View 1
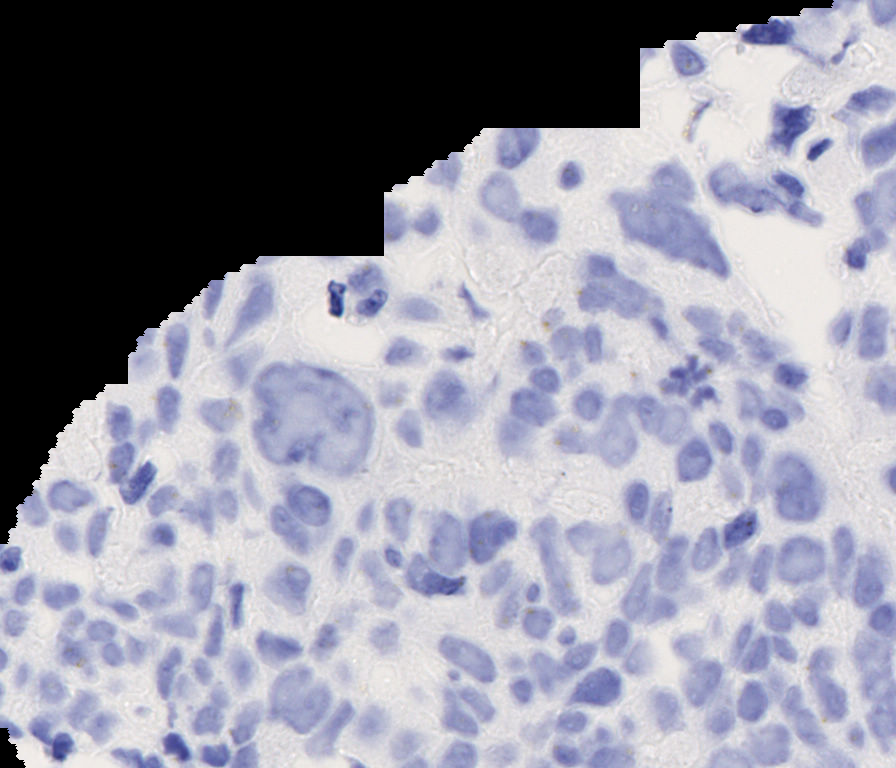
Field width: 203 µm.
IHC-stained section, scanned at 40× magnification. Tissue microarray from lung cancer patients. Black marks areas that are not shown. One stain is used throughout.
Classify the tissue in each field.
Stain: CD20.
Tumor cells.
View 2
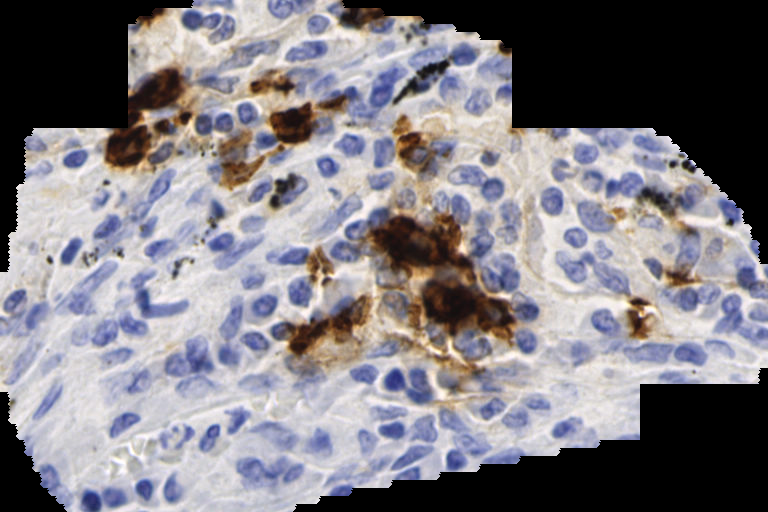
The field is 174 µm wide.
Immune cells.
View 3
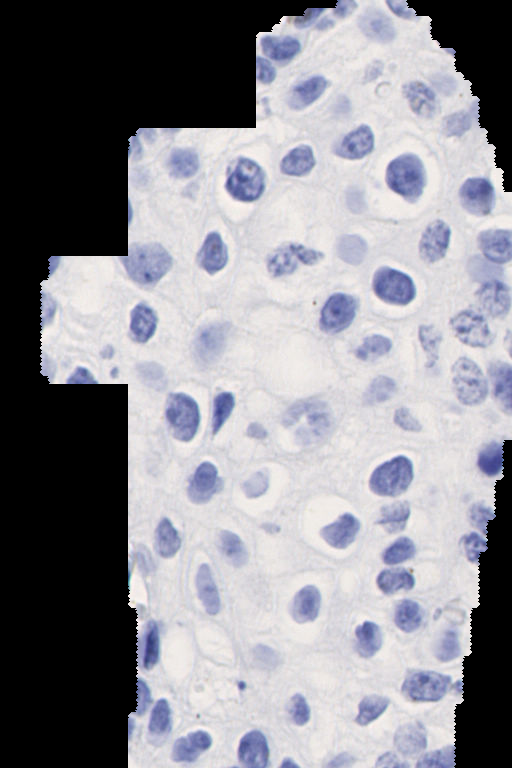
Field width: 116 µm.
Tumor cells.
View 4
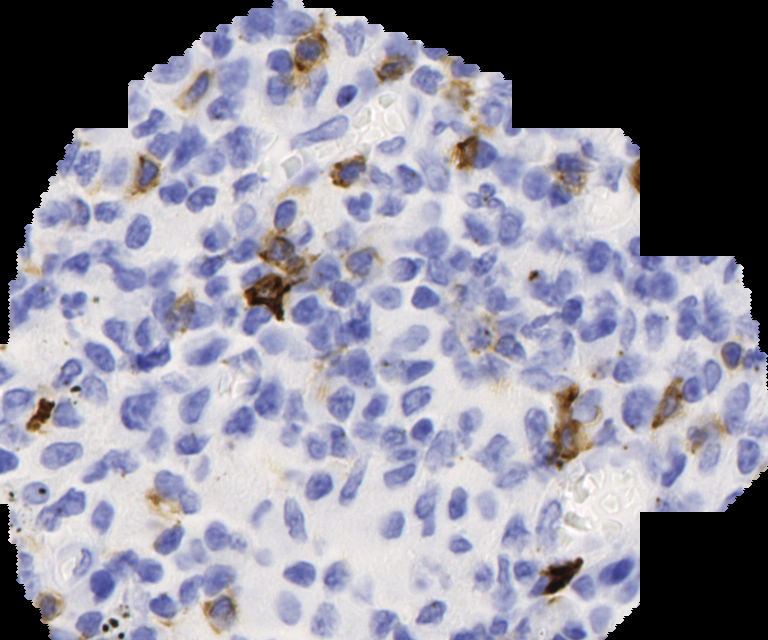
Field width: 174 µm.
Immune cells.
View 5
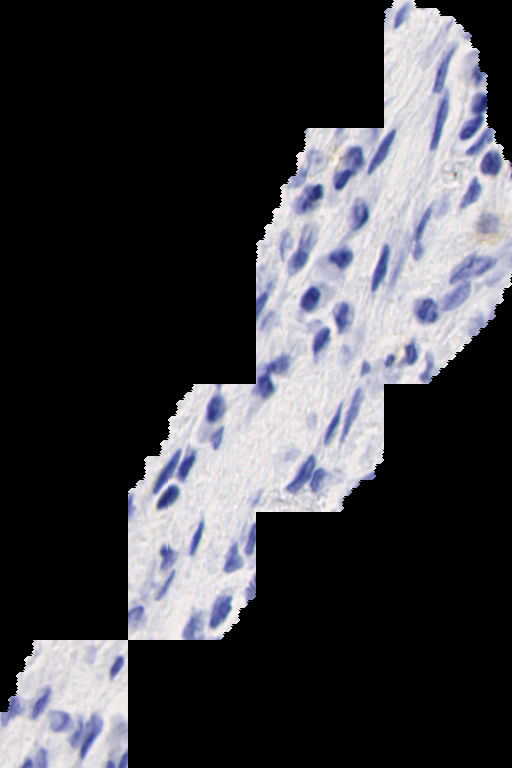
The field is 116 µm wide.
Stromal tissue.
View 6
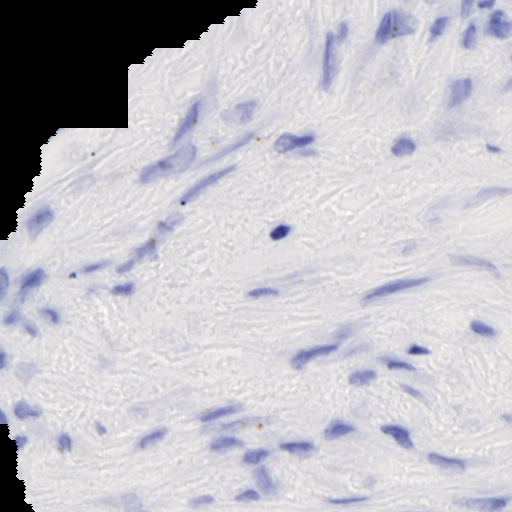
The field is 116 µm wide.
Stromal tissue.